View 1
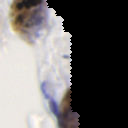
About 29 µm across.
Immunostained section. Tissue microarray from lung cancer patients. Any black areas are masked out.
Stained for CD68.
Alveolar tissue.
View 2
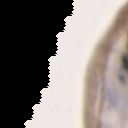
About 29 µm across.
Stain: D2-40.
This field shows alveolar tissue.
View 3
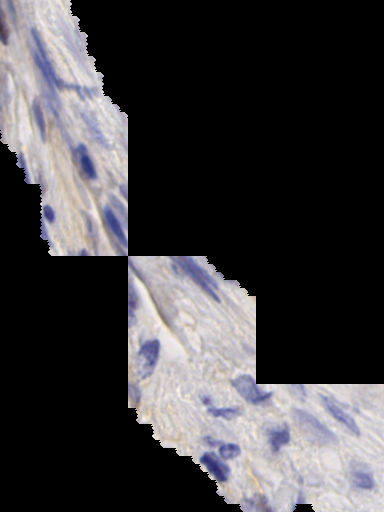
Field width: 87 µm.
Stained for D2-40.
Predominantly stroma.